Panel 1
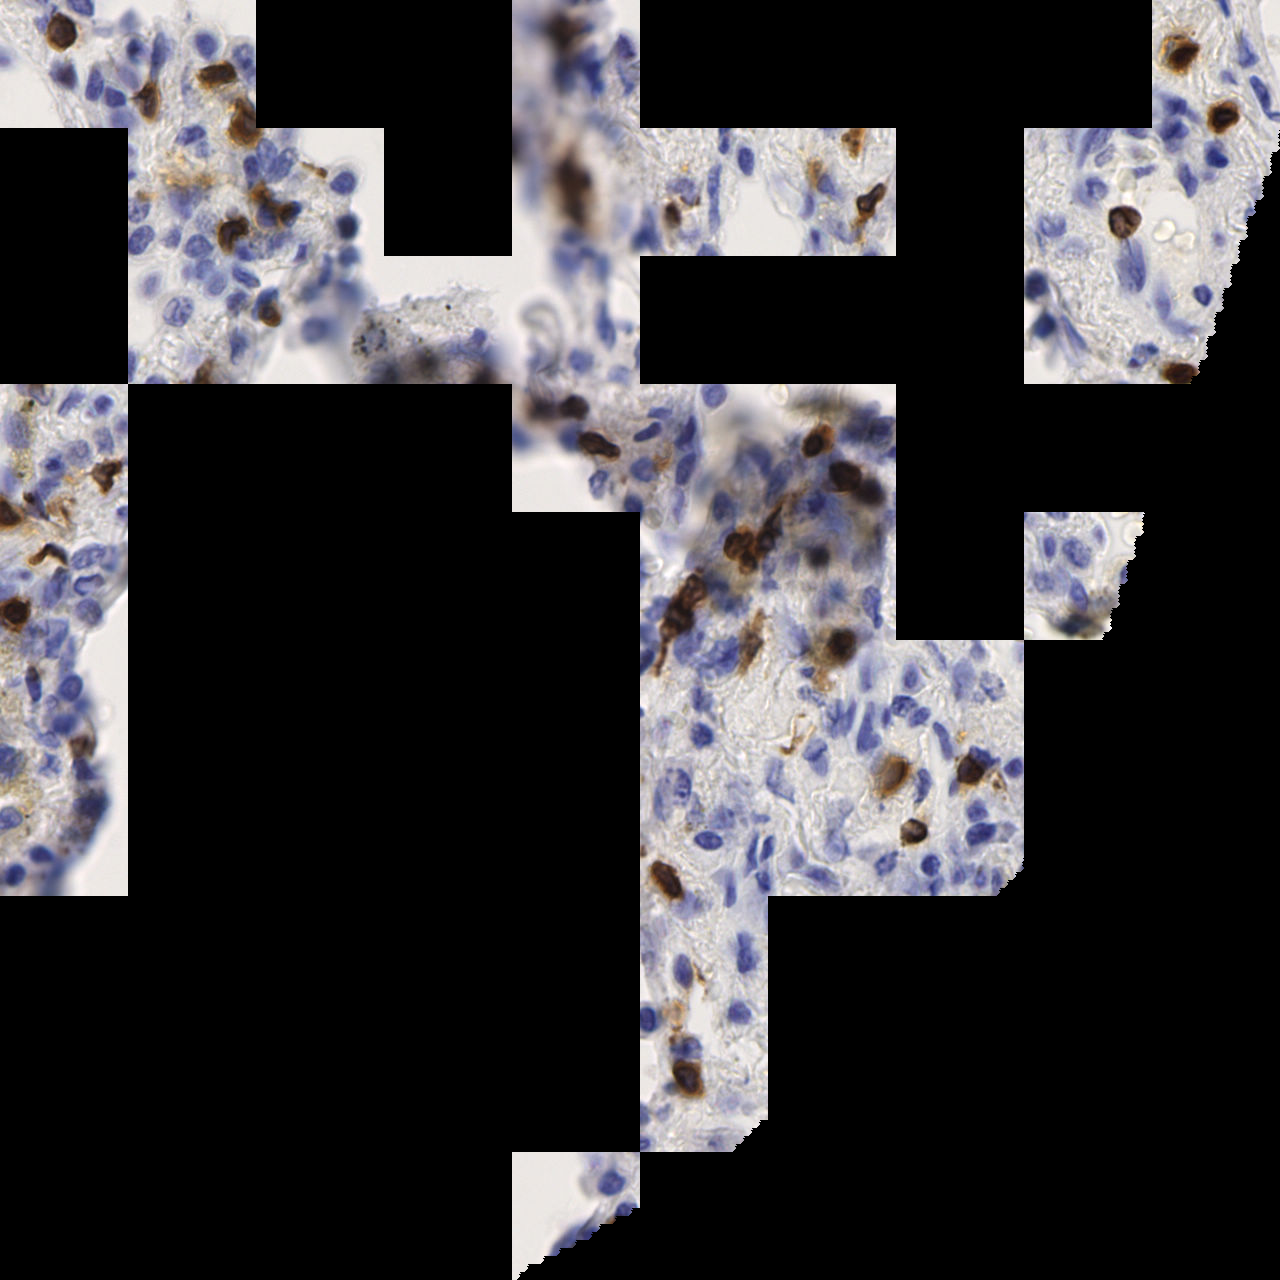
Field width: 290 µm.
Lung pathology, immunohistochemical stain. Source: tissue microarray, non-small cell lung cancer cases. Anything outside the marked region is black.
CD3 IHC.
This field shows alveoli.
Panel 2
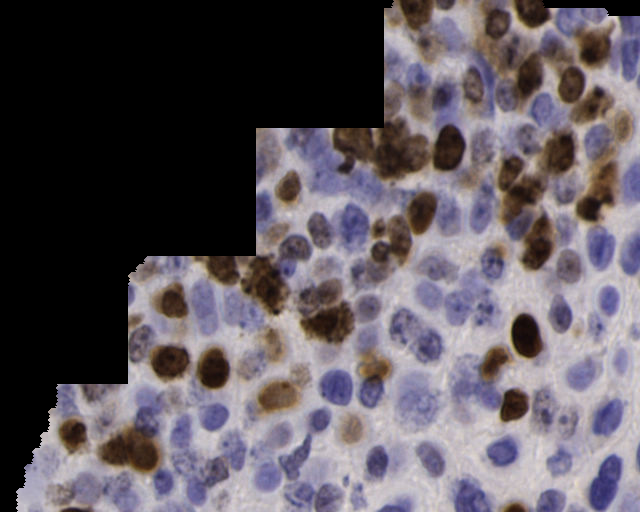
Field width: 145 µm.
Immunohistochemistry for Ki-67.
The region was marked as tumor cells.
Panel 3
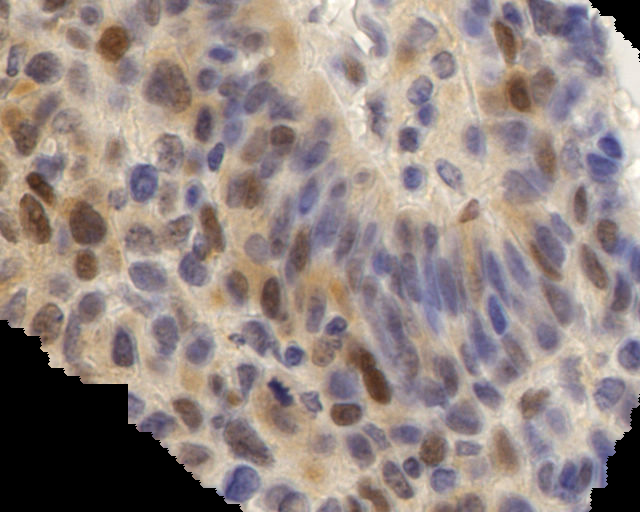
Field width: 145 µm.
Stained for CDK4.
This field shows tumor cells.
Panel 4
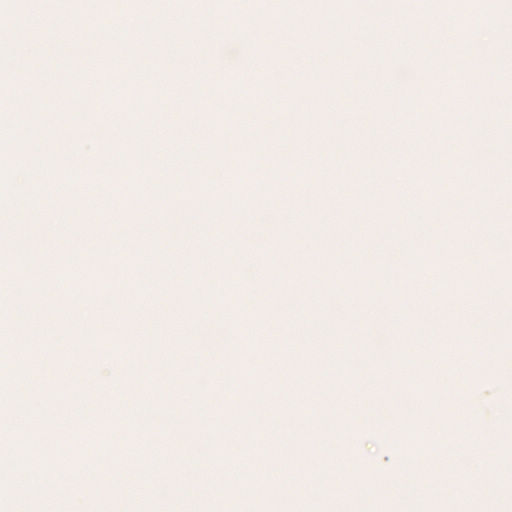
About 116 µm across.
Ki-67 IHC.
Tissue type: background.